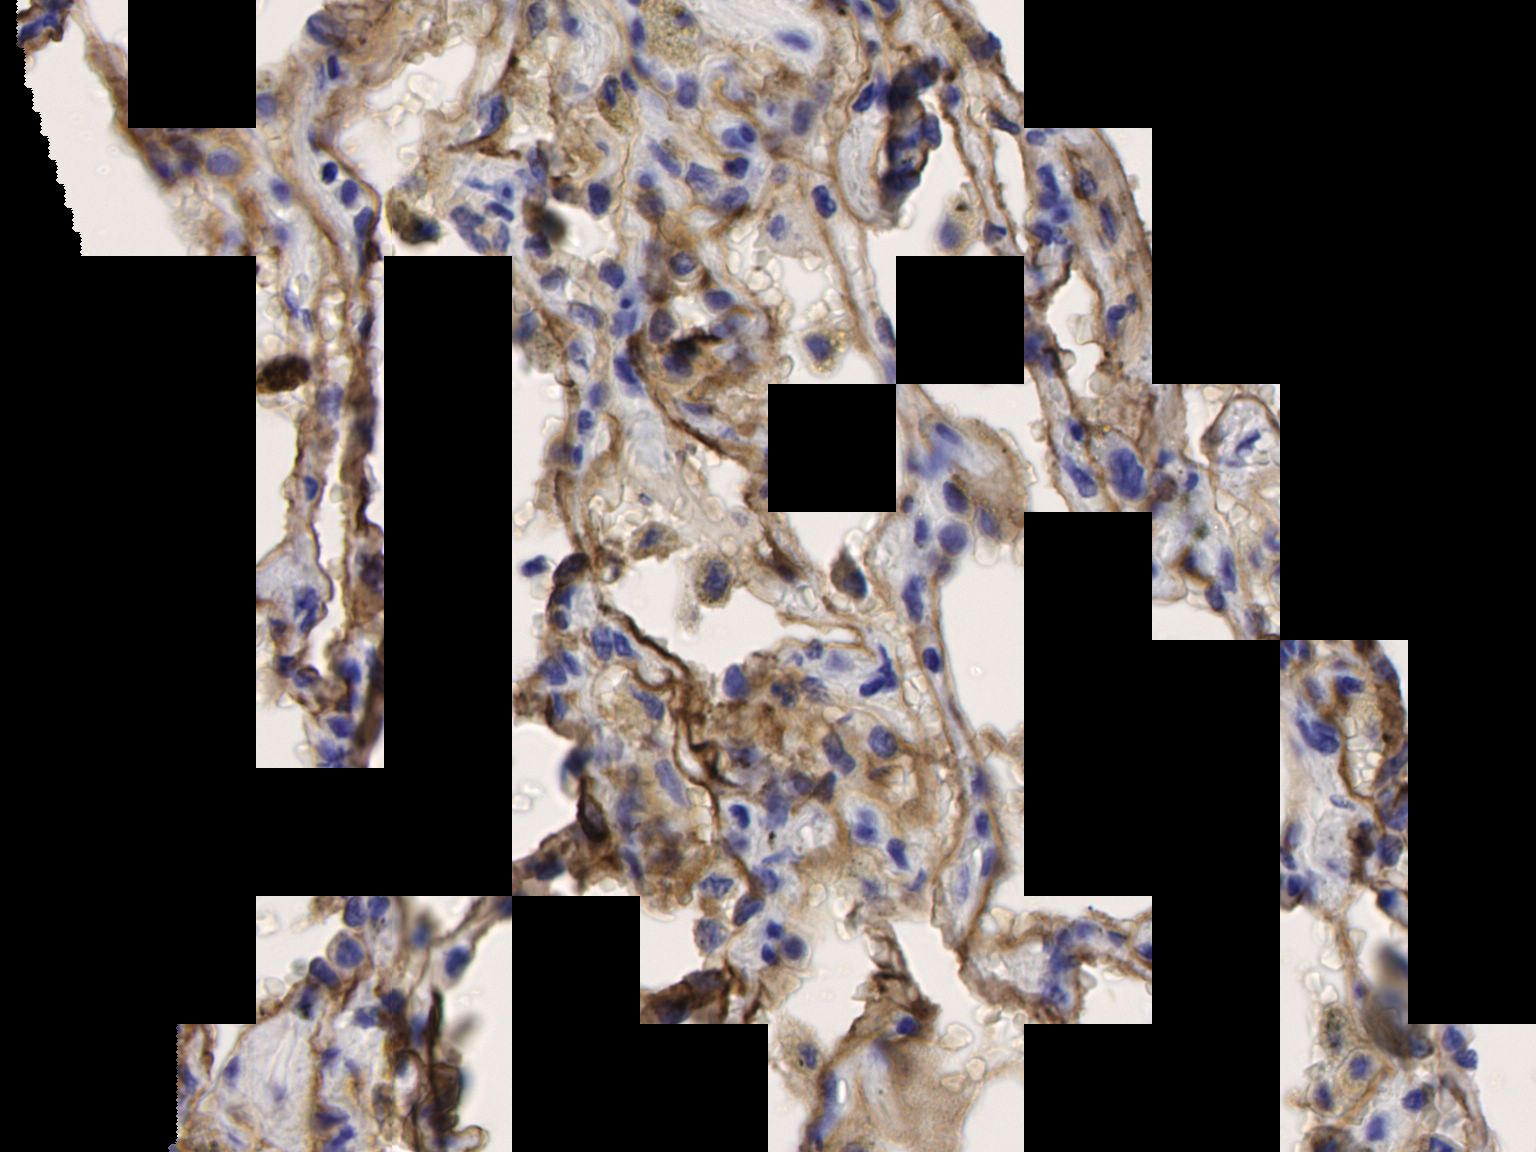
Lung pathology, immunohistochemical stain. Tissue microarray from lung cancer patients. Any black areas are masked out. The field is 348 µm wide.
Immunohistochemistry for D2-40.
The region was marked as alveolar tissue.